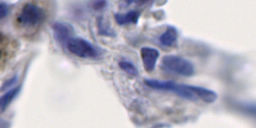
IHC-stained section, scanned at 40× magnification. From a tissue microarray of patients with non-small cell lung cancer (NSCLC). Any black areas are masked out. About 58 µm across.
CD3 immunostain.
{"tissue": "alveoli"}